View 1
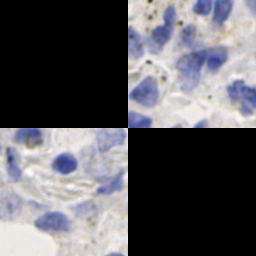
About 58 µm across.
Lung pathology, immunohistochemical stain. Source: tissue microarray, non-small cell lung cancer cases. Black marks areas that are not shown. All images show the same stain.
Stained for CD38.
Alveolar tissue.
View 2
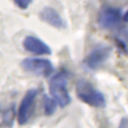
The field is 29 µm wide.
Alveolar tissue.